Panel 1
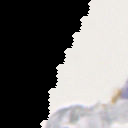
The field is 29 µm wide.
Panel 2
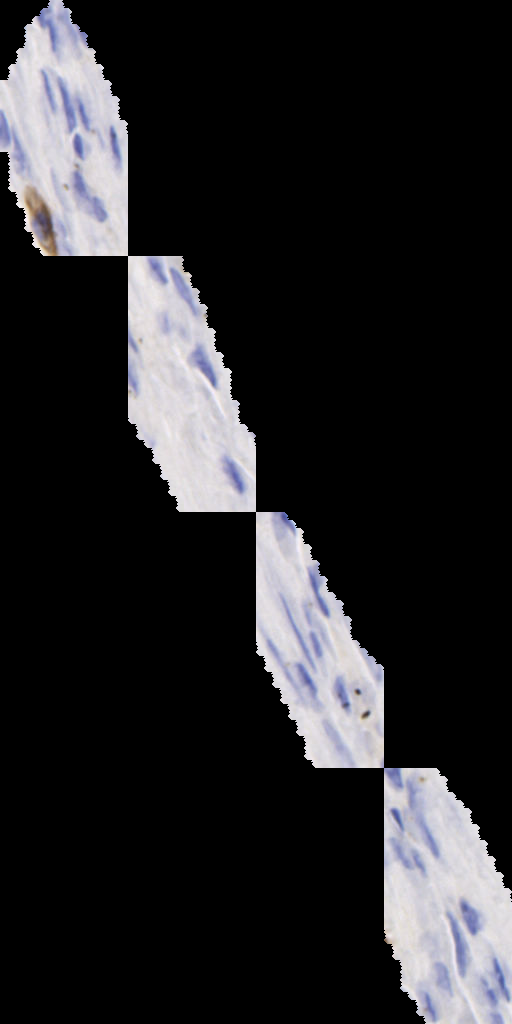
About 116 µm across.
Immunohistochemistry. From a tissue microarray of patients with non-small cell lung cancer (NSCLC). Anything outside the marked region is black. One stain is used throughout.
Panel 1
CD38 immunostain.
Alveolar tissue.
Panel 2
Predominantly stromal tissue.